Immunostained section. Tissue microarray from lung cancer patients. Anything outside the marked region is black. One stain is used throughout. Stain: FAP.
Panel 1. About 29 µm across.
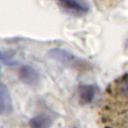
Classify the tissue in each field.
Alveolar tissue.
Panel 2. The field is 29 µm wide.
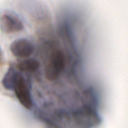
Alveolar tissue.
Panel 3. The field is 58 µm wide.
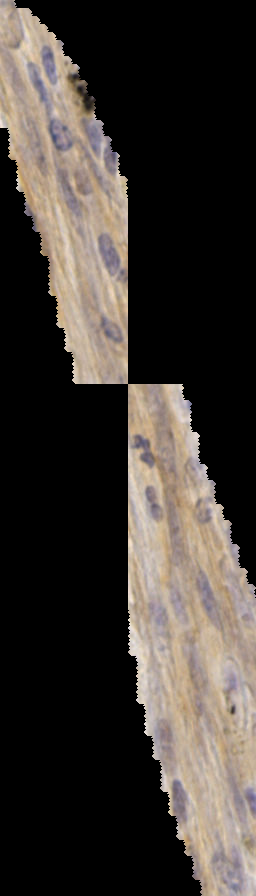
Stroma.
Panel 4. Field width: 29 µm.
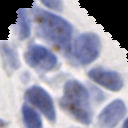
Tumor.